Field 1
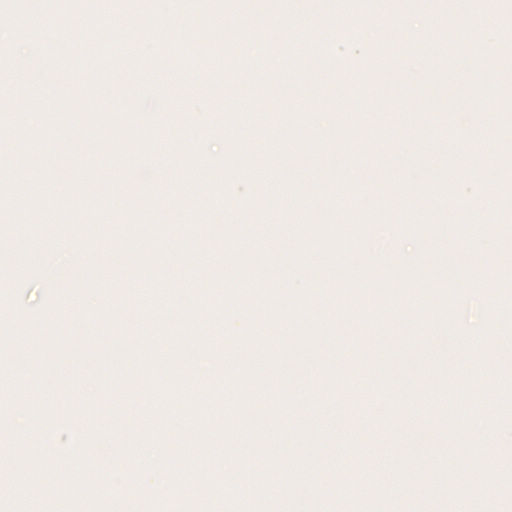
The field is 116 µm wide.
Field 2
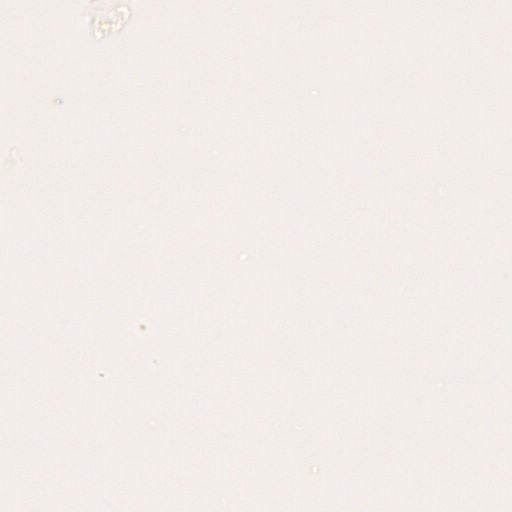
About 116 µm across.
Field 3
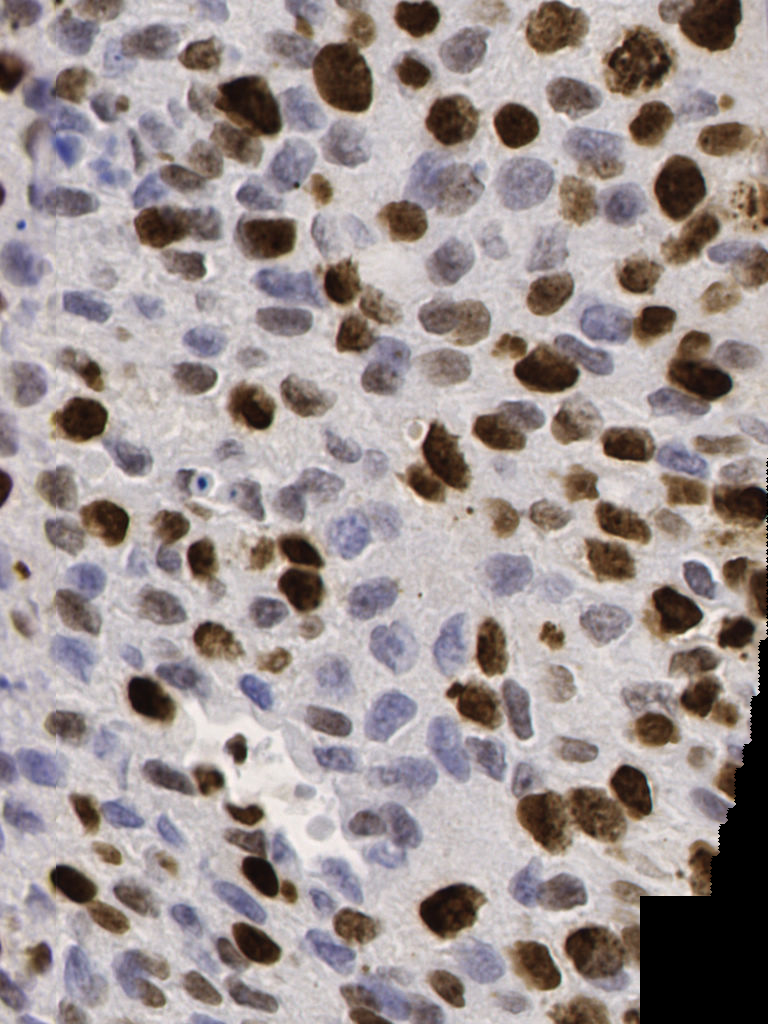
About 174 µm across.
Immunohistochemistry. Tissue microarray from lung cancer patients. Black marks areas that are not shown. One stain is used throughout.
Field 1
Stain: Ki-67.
Labeled "background".
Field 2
Tissue type: background.
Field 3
Predominantly tumor cells.